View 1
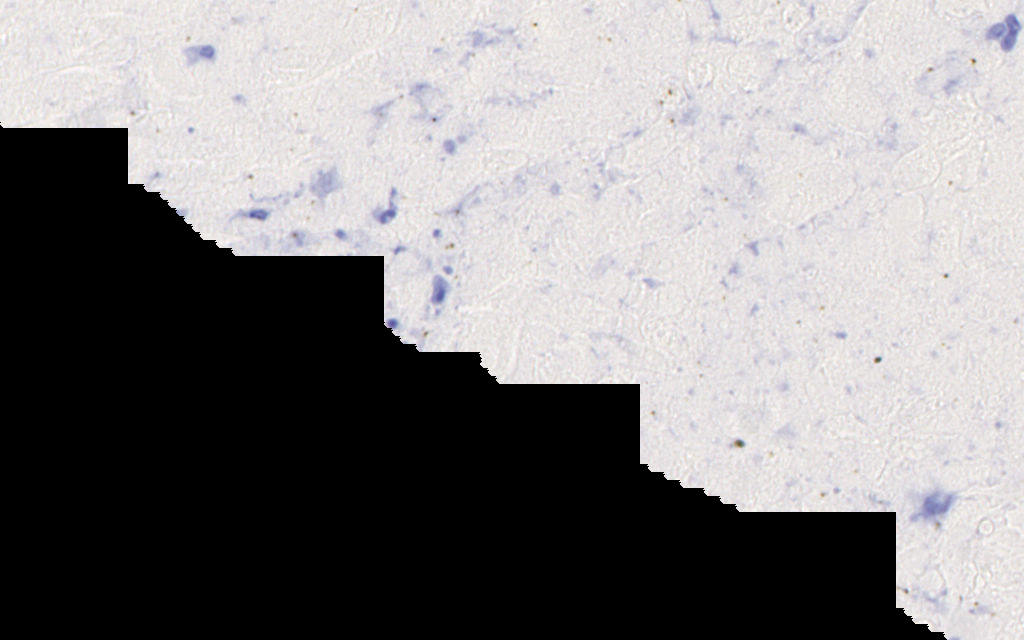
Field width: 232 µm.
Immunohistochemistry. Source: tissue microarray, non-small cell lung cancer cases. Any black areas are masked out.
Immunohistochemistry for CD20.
{"tissue": "necrosis"}
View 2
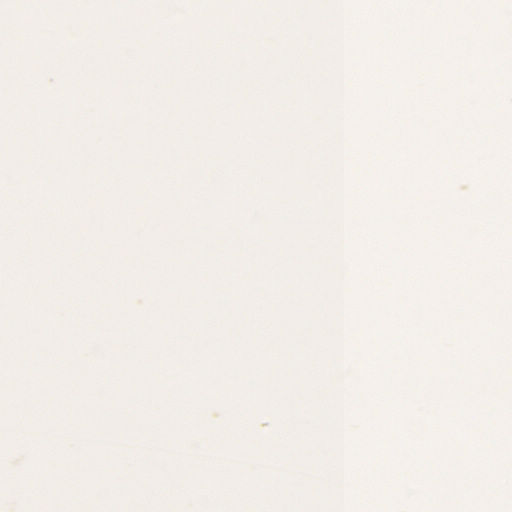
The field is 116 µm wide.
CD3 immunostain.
{"tissue": "background"}